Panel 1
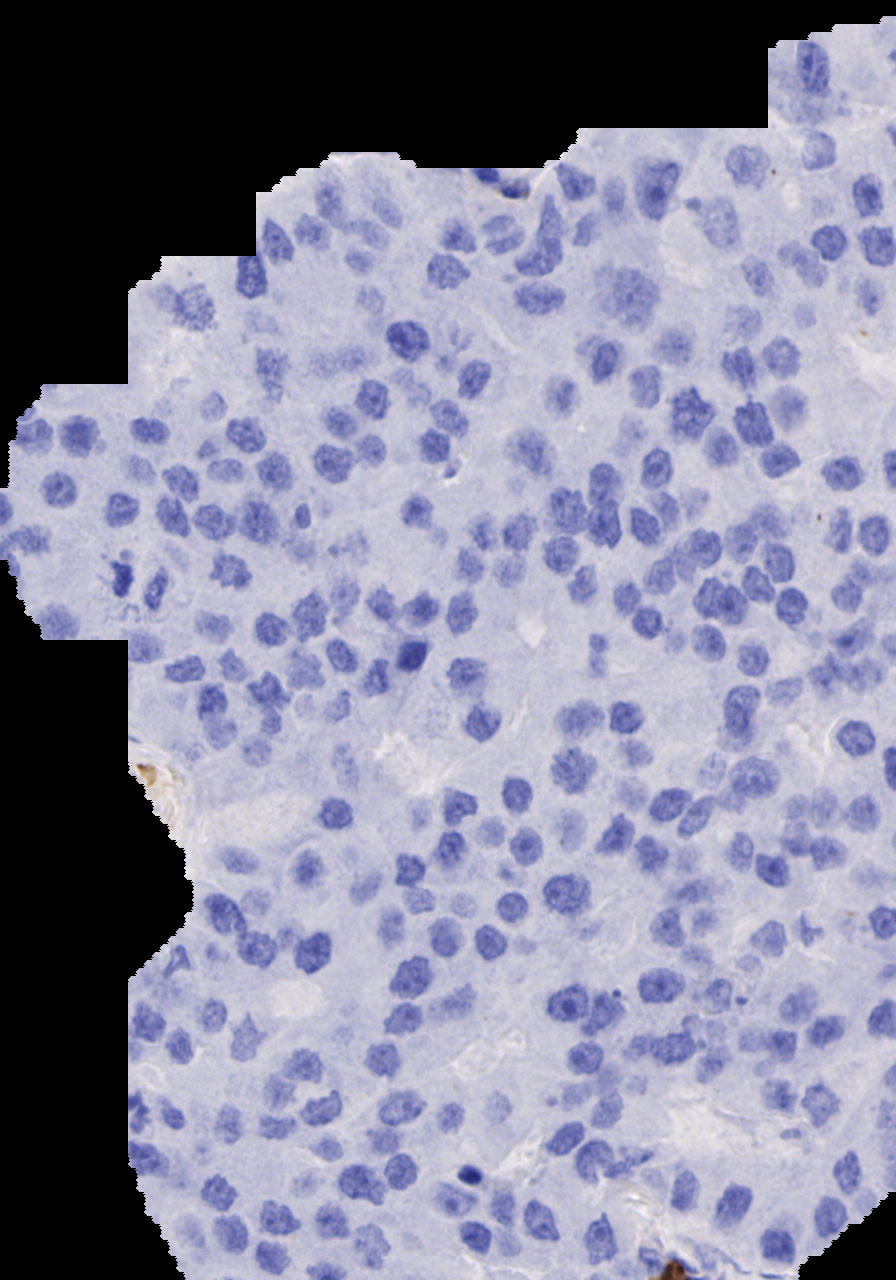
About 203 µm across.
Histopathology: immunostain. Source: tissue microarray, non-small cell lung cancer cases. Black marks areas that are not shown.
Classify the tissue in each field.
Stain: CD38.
Tumor tissue.
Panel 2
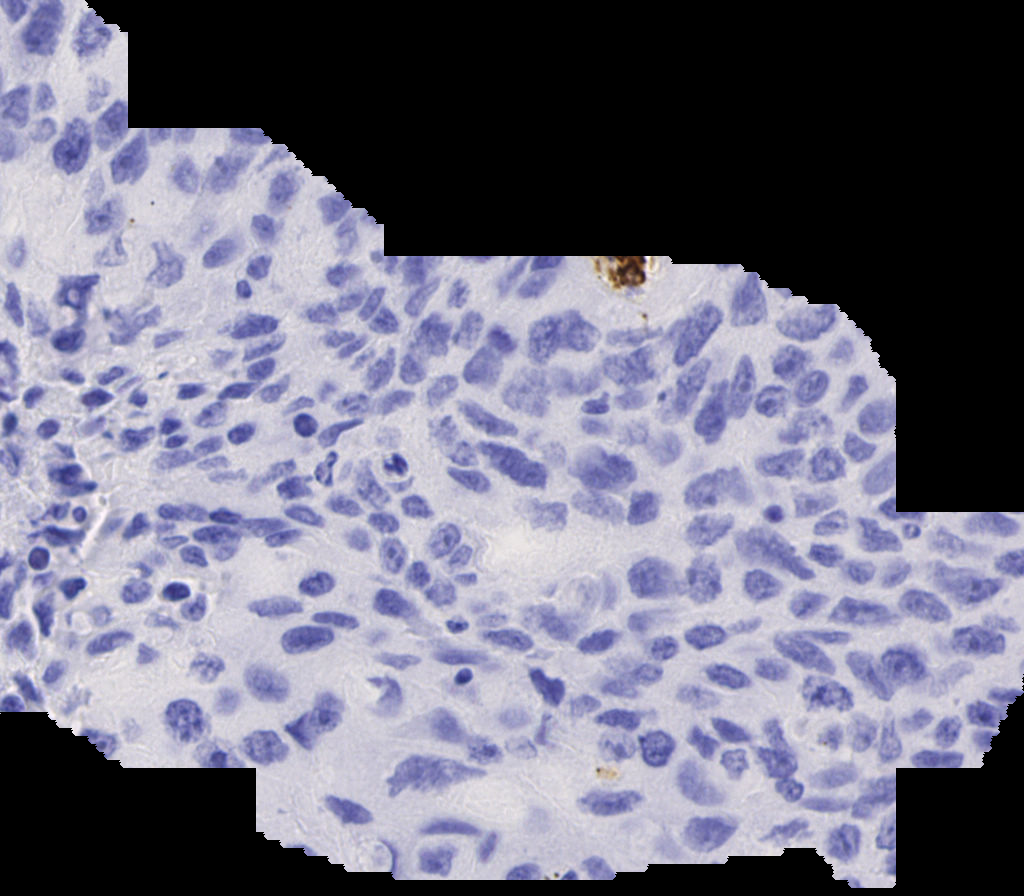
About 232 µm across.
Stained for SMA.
Tumor tissue.
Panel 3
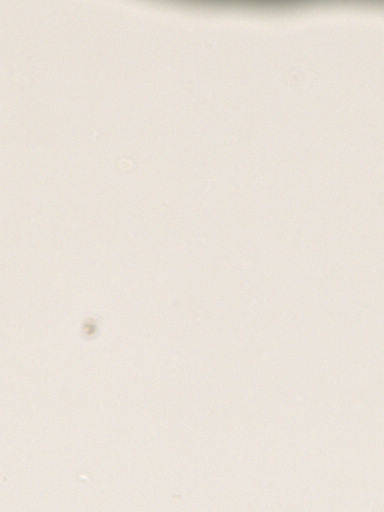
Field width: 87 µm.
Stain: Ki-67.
Background.
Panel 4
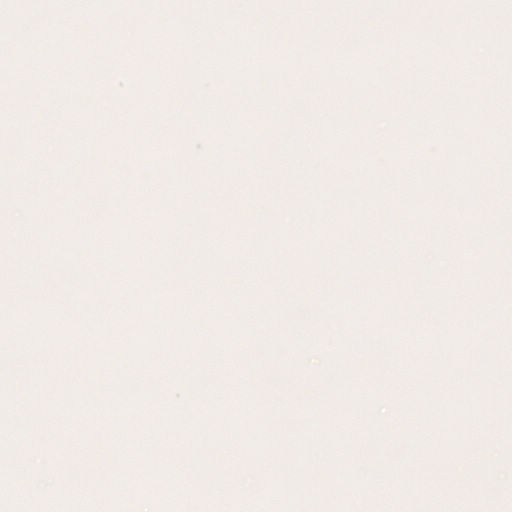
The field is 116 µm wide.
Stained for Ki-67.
Background.